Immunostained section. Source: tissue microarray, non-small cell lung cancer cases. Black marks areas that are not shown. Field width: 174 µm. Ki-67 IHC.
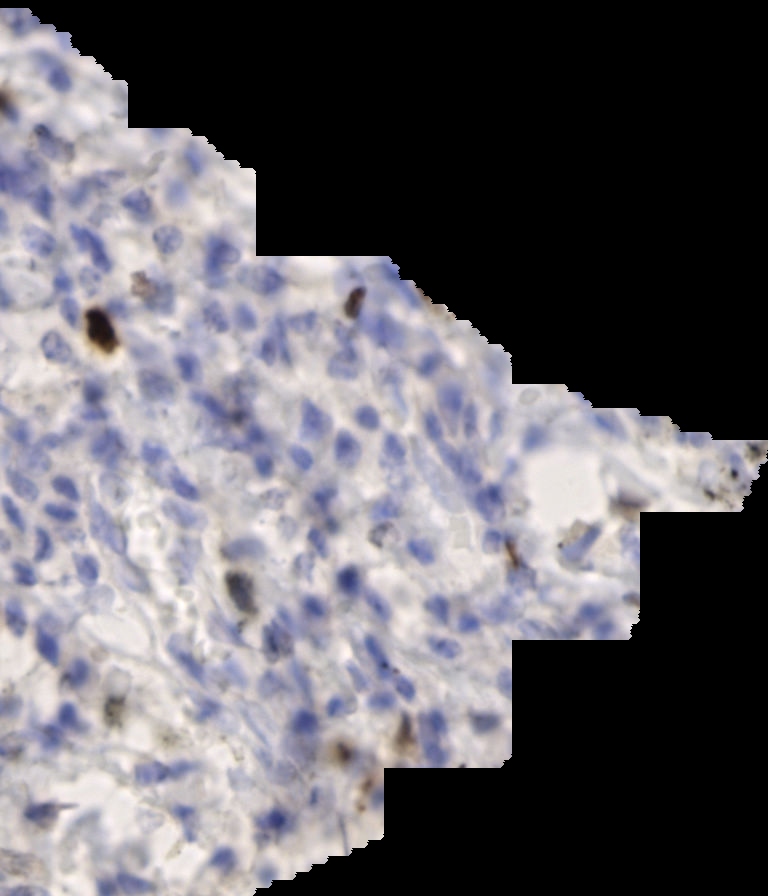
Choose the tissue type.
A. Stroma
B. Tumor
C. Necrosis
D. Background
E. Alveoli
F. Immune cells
A. Stroma